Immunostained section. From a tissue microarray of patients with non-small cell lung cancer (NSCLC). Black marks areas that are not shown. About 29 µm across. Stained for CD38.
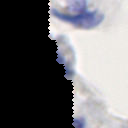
Alveolar tissue.